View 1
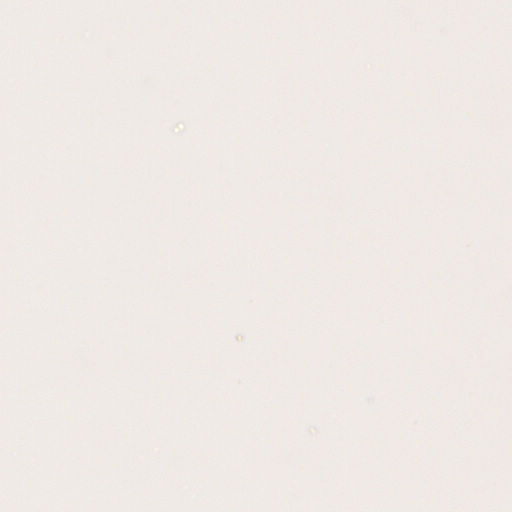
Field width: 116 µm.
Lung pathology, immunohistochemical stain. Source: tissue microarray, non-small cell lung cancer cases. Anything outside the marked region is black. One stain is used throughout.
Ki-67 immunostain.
Tissue type: background.
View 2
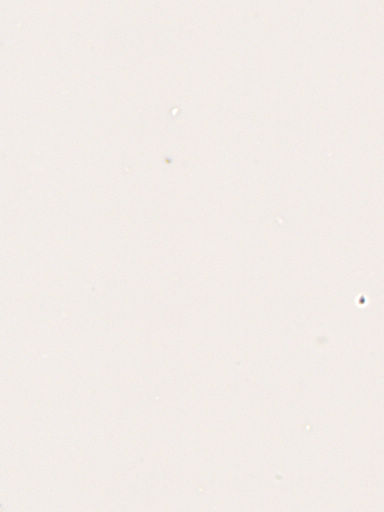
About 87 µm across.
Labeled "background".